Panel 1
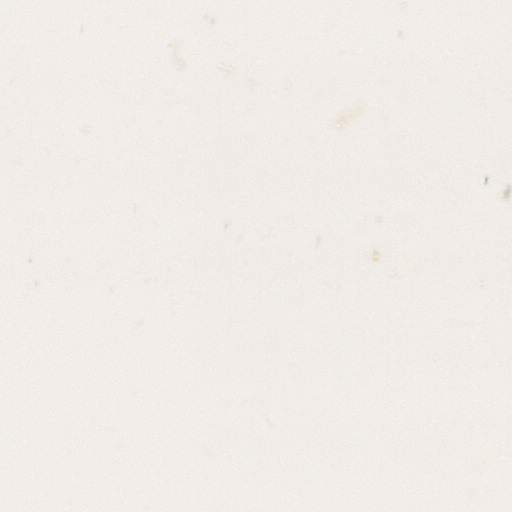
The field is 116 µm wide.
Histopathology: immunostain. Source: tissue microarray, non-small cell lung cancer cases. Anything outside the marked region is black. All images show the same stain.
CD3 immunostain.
Background.
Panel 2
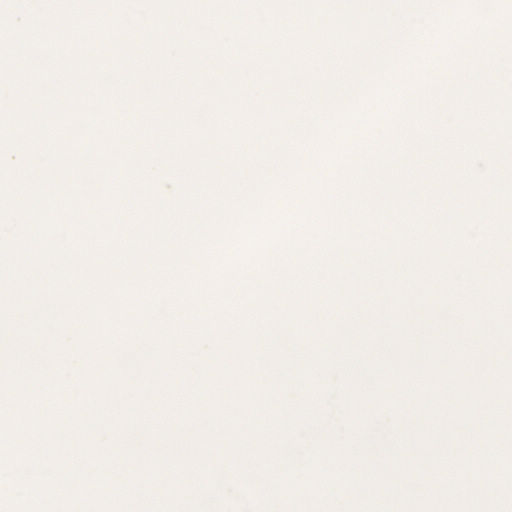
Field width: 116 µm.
Background.
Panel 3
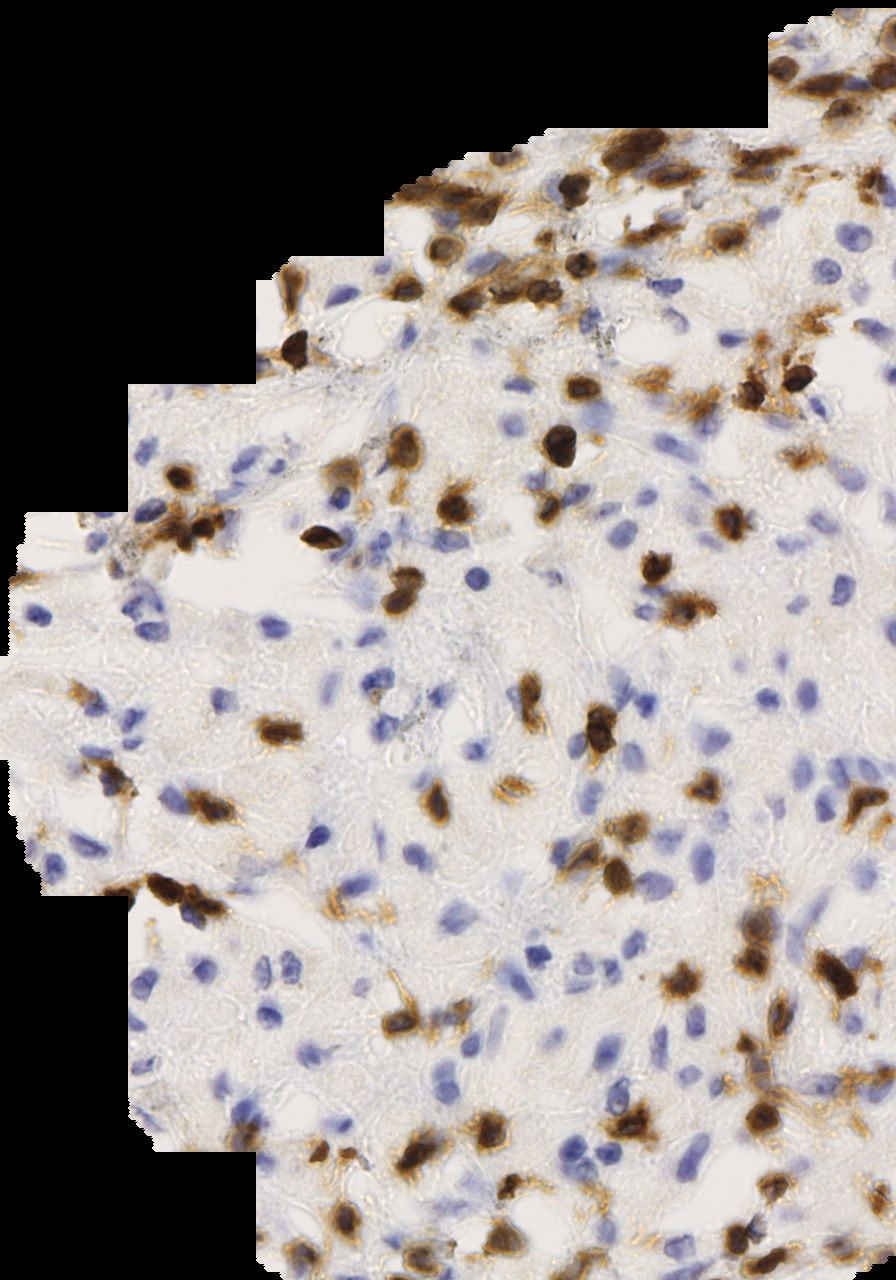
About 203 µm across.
Tissue type: immune cells.
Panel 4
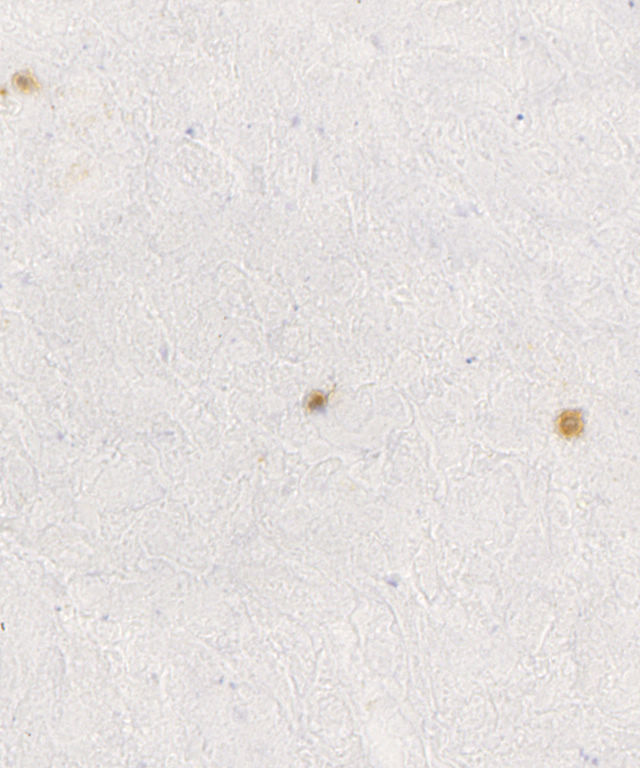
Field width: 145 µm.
Tissue type: necrosis.
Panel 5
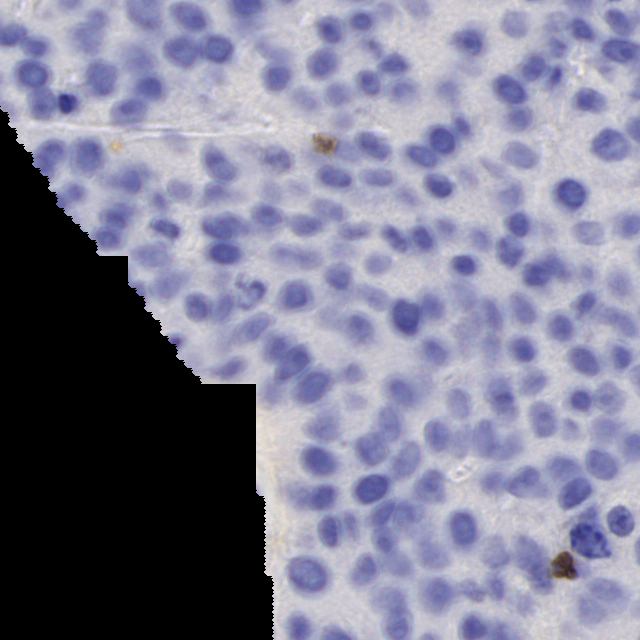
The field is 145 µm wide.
The field consists mainly of tumor cells.